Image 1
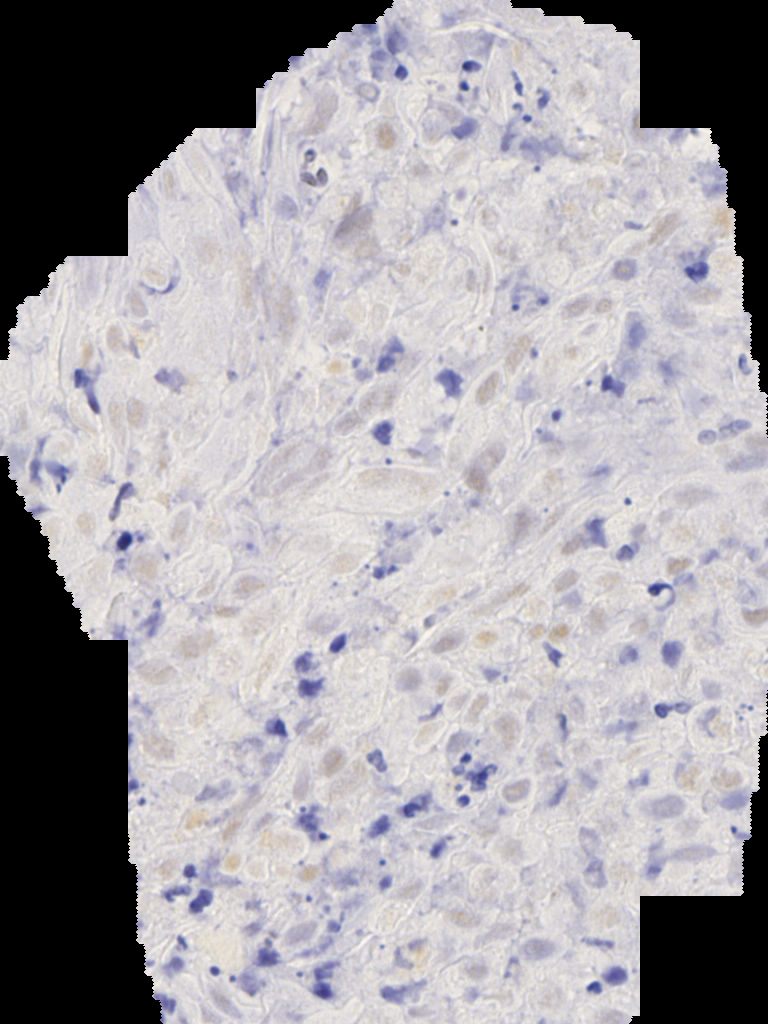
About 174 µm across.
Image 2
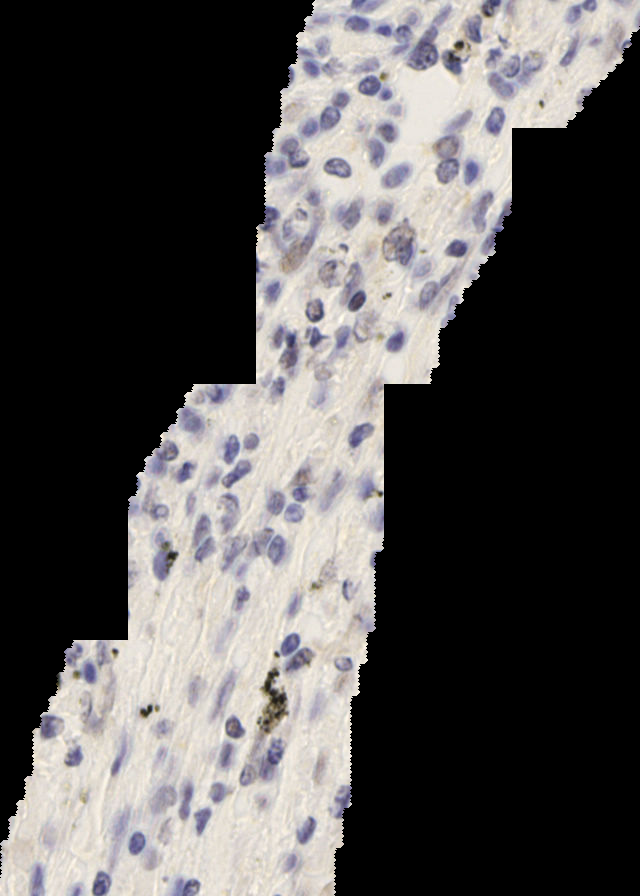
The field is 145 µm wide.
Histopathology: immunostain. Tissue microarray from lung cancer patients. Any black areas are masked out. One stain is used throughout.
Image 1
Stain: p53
Tissue: necrosis
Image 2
Tissue: stroma